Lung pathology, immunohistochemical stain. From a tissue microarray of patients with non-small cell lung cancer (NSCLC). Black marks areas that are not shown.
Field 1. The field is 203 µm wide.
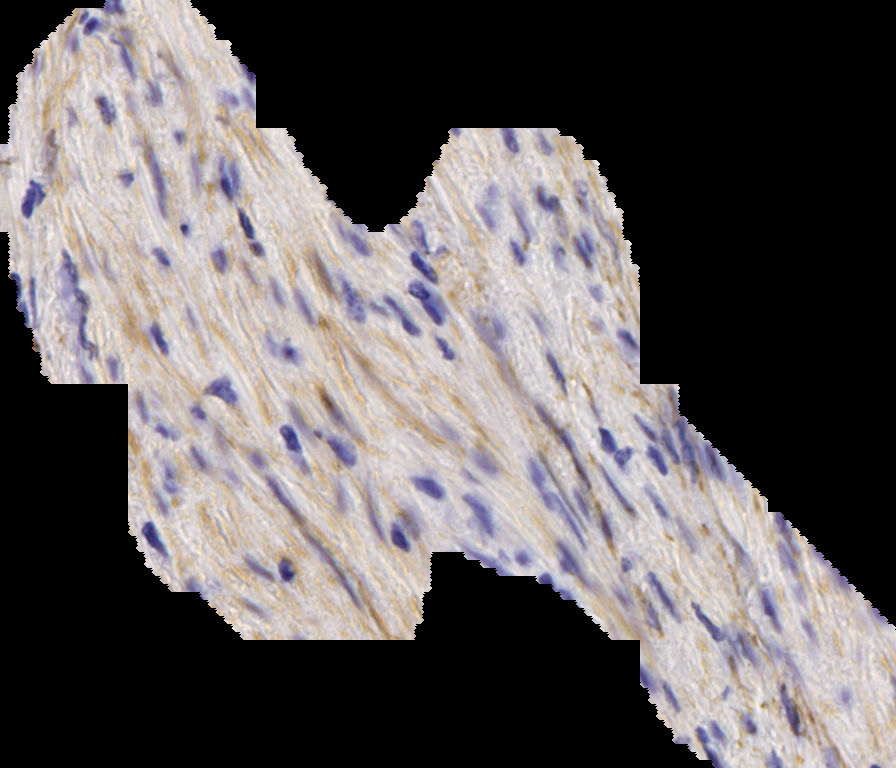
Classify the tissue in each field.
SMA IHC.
Stromal tissue.
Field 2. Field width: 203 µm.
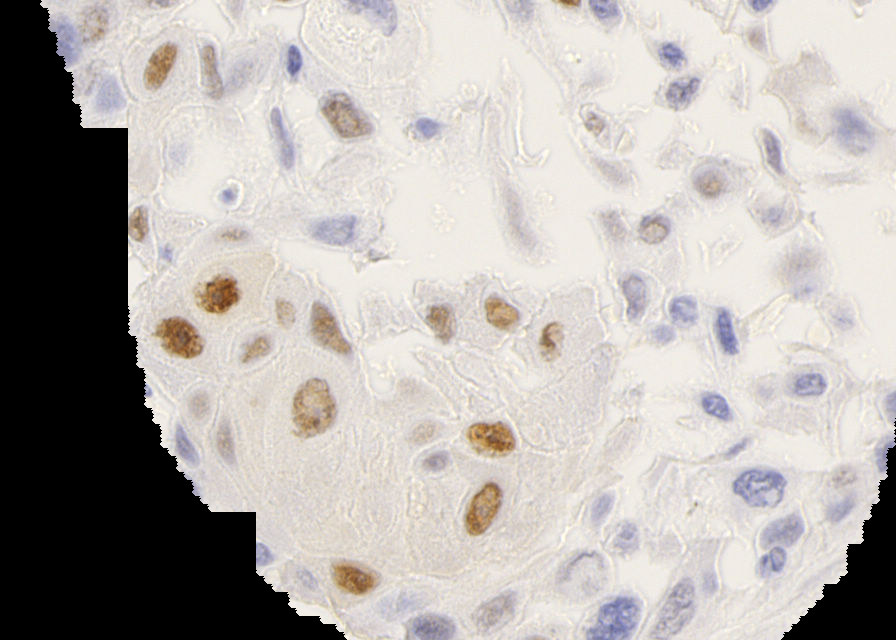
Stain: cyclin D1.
Tumor cells.
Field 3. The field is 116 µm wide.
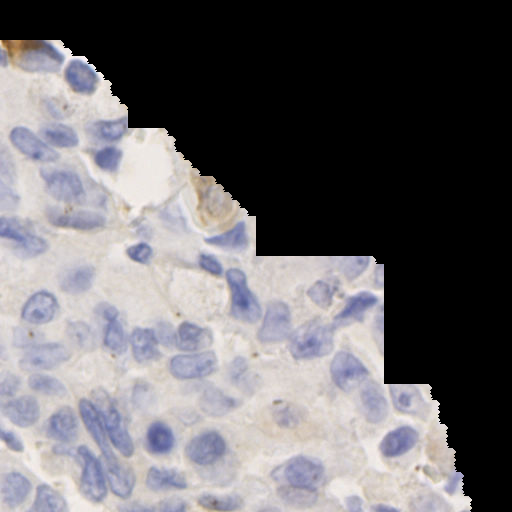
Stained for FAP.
Tumor cells.
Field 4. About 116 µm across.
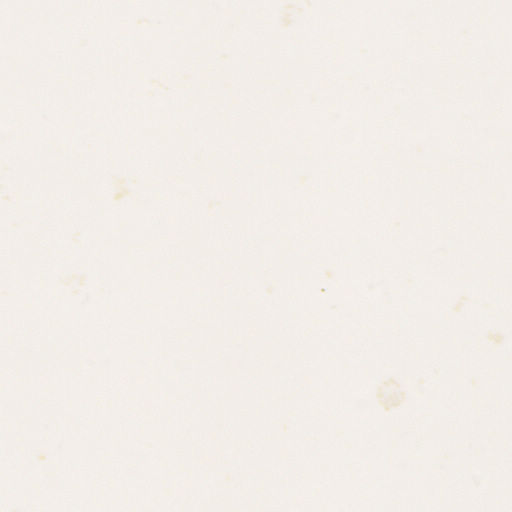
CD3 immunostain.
Background.